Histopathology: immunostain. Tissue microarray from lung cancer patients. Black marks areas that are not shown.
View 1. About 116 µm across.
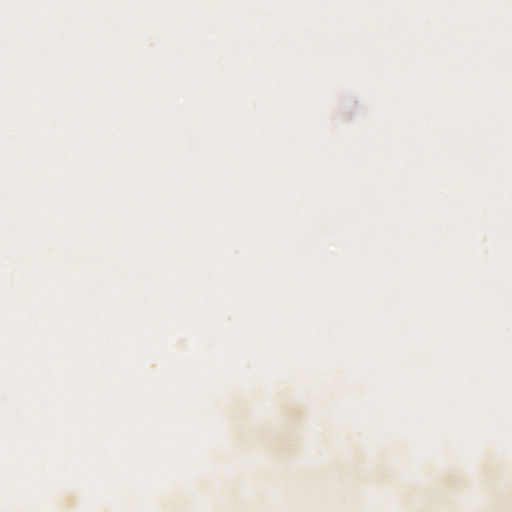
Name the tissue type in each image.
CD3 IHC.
Background.
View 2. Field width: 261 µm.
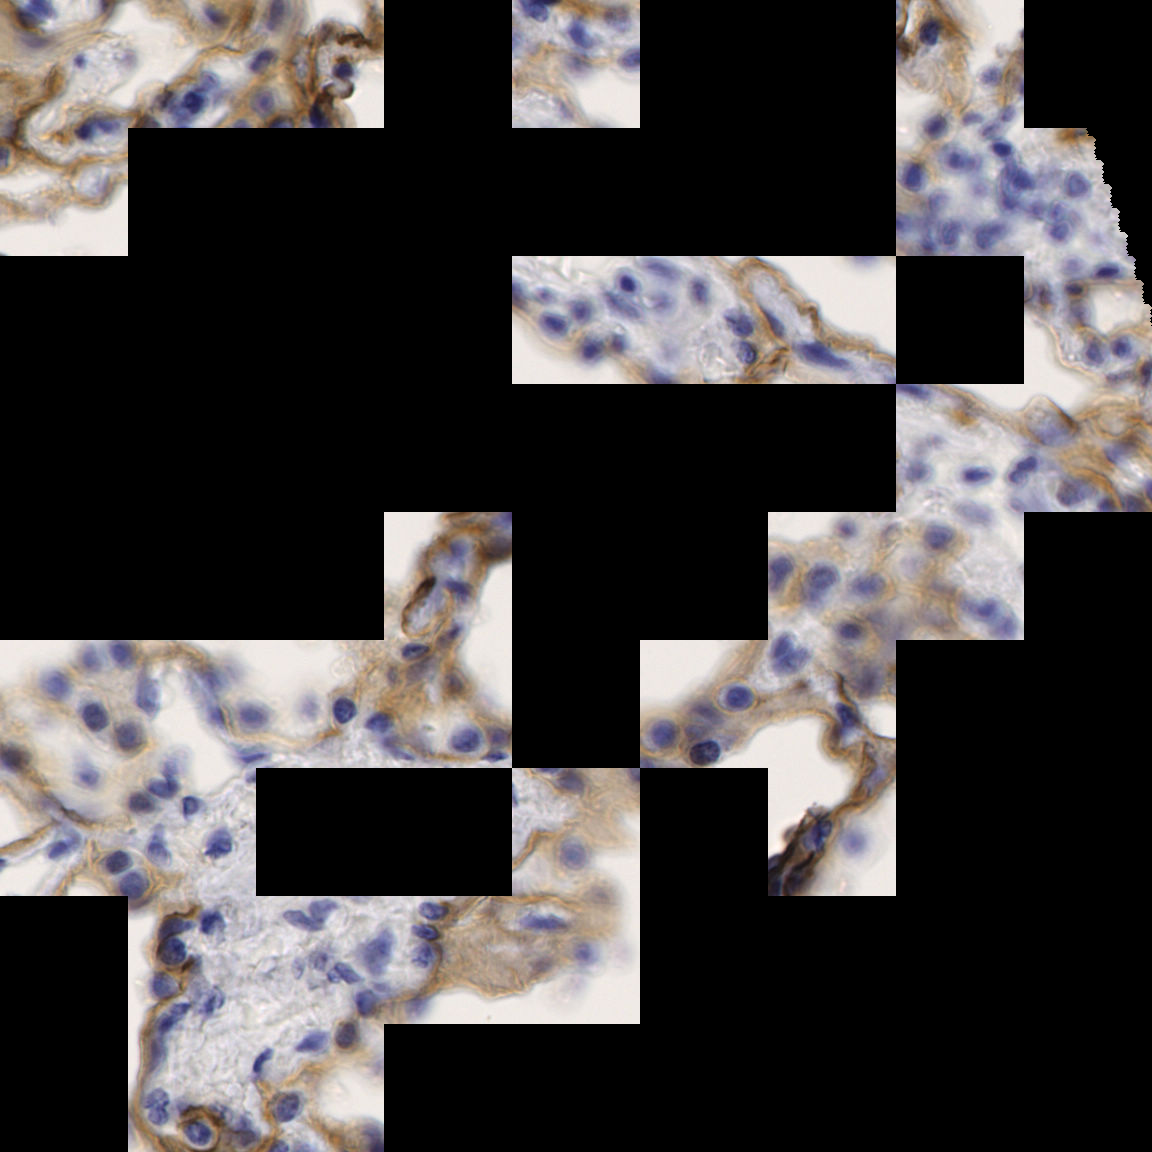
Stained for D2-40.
Alveoli.
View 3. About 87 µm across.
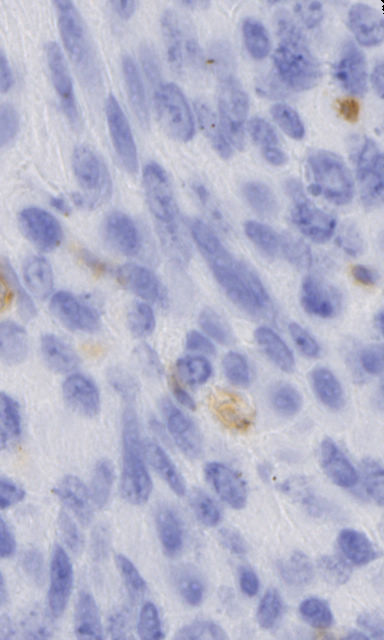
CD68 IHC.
Tumor.